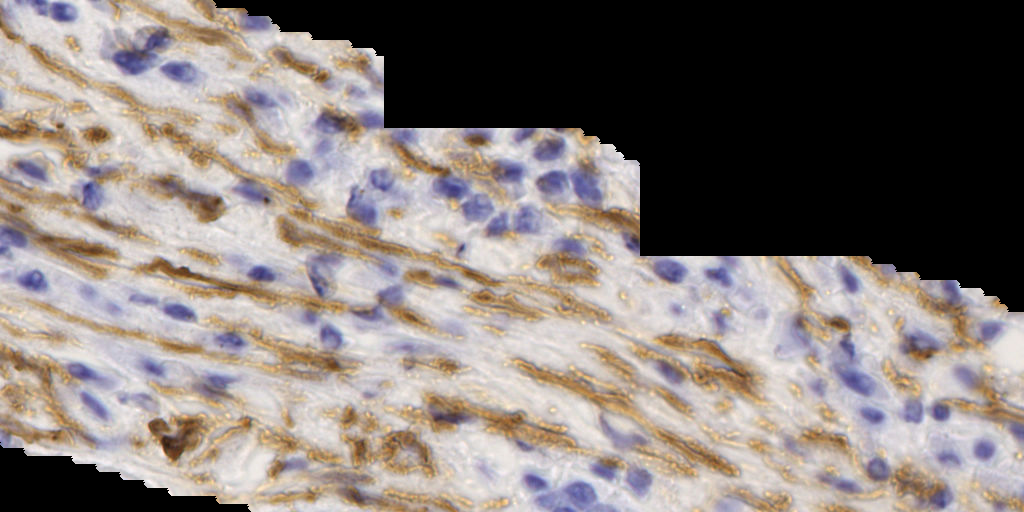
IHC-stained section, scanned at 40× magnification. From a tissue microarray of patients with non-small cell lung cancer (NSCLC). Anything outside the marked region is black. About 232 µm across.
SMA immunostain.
The region was marked as stroma.